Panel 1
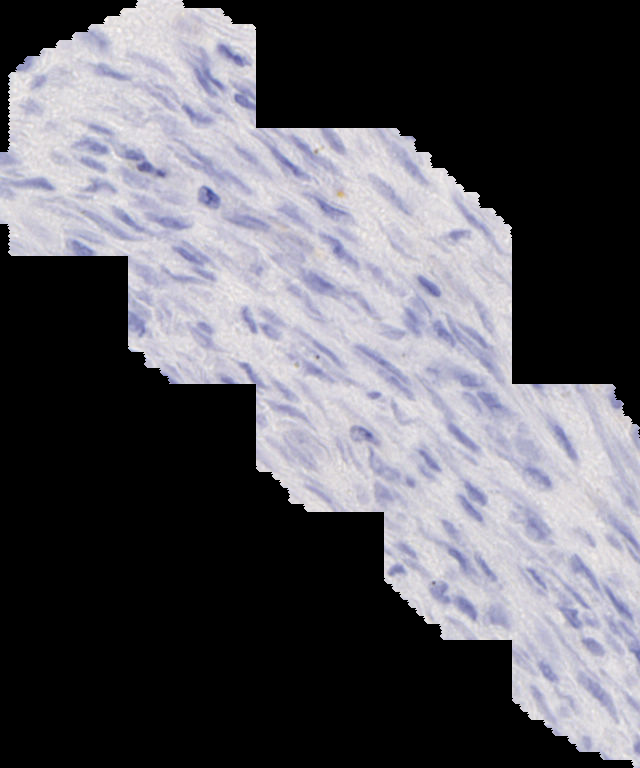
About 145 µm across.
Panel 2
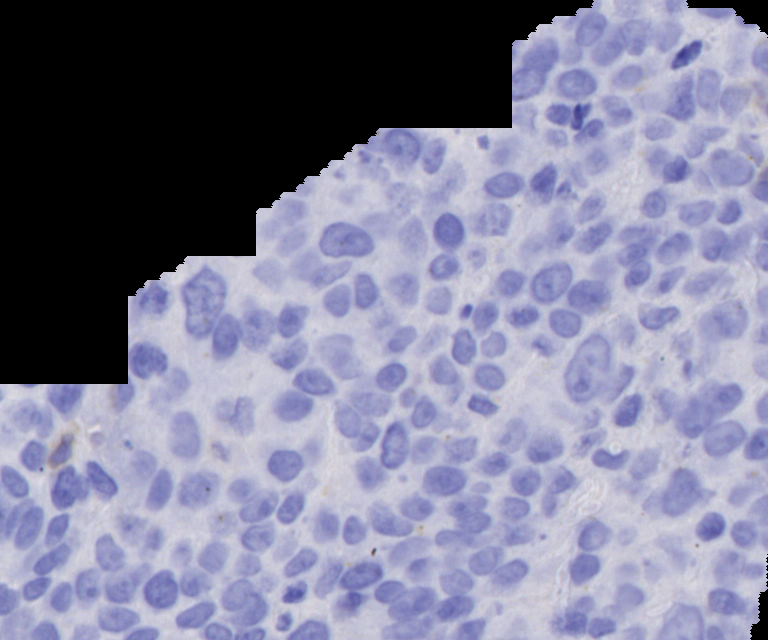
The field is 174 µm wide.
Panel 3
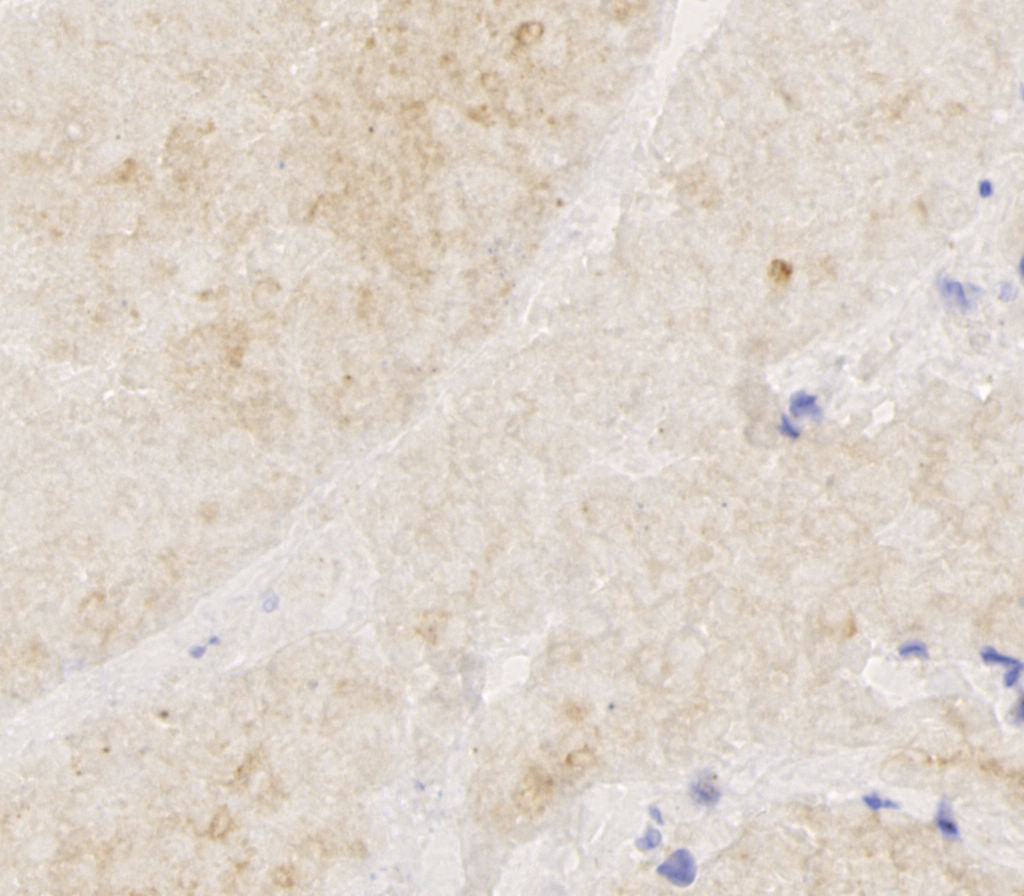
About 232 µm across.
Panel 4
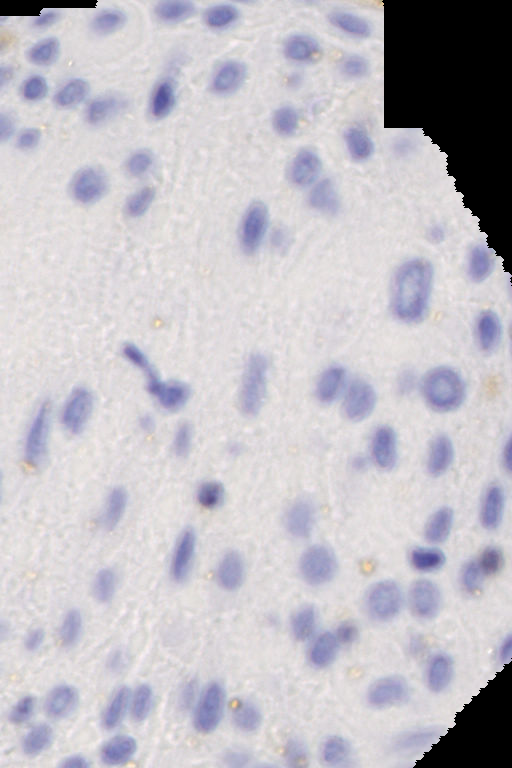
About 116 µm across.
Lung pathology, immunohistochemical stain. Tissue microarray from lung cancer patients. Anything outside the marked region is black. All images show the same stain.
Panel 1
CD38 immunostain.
{"tissue": "stroma"}
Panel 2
{"tissue": "tumor"}
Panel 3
{"tissue": "necrosis"}
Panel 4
{"tissue": "tumor"}